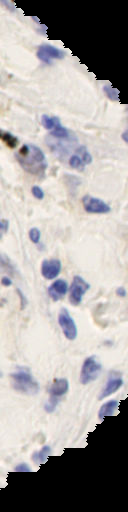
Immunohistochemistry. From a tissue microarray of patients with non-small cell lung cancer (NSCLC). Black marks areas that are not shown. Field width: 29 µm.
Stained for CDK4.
{"tissue": "stroma"}